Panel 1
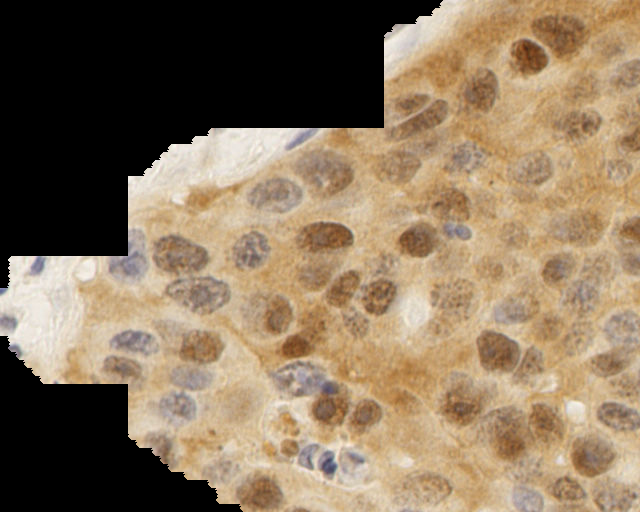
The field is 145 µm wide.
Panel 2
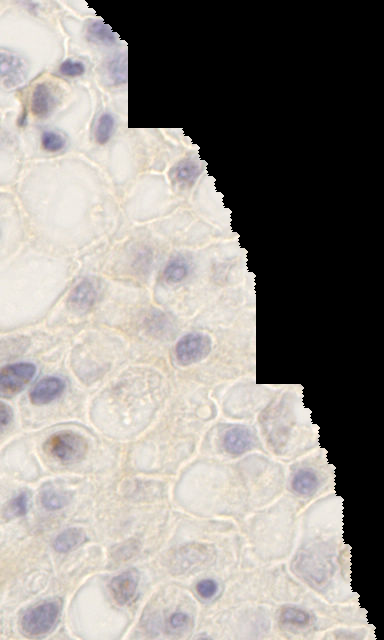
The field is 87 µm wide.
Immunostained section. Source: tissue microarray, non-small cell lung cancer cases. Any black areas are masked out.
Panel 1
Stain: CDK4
Tissue: tumor
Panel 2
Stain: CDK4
Tissue: tumor